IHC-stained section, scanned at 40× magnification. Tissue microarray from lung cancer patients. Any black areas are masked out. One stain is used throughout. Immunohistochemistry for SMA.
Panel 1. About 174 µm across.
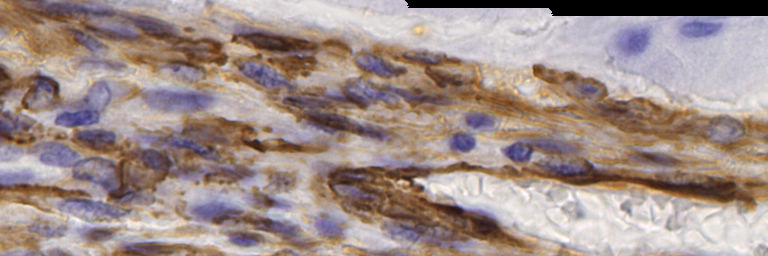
This field shows stromal tissue.
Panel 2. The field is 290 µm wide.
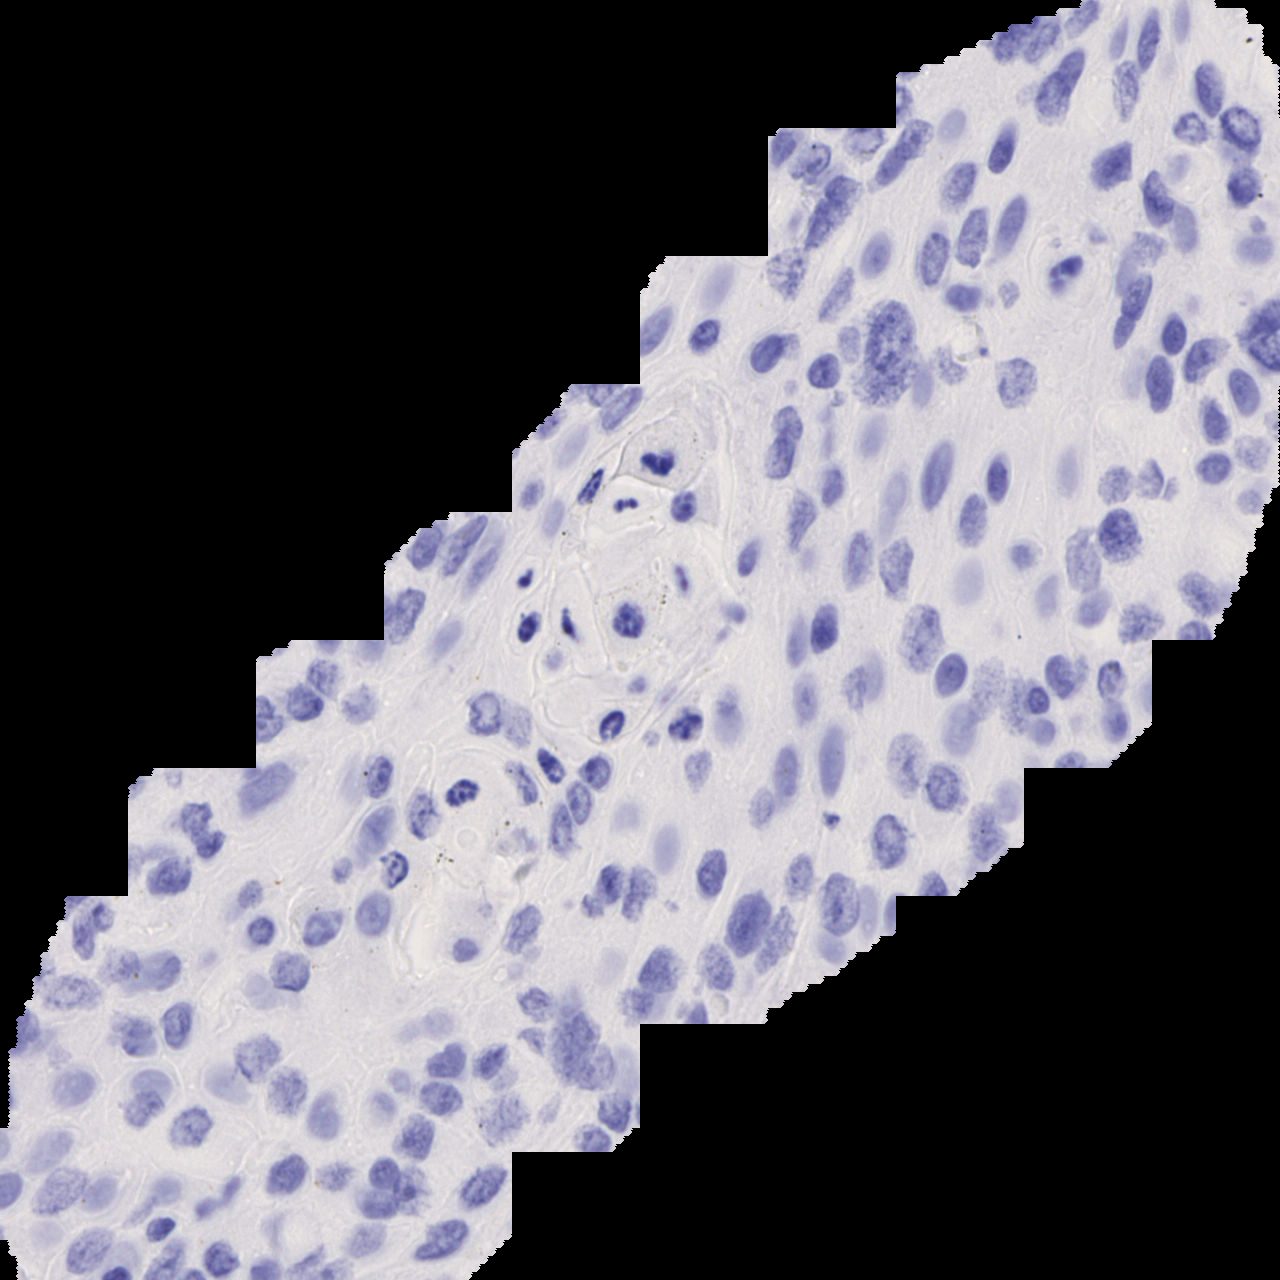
Predominantly tumor cells.
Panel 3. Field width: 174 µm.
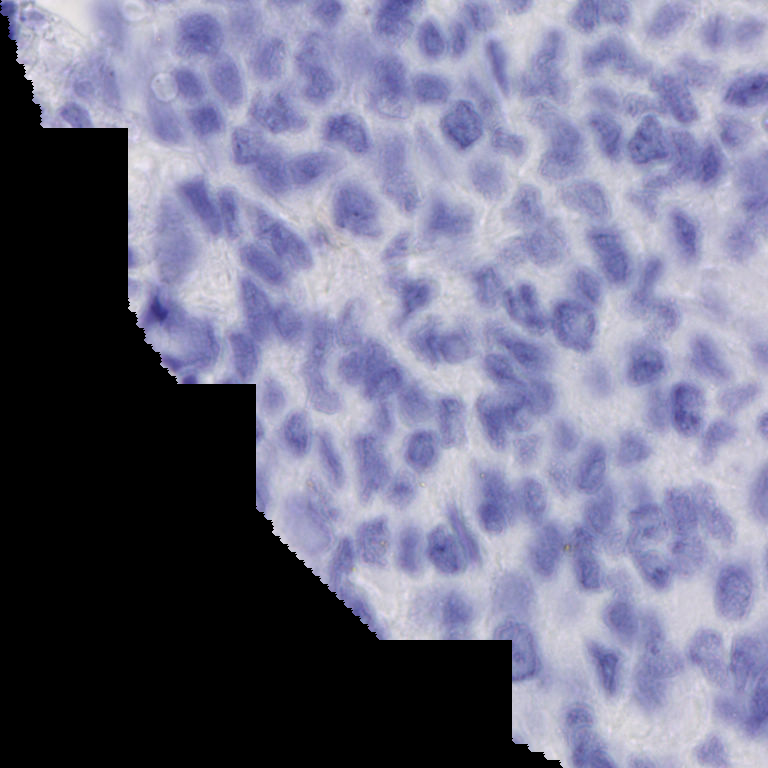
The field consists mainly of tumor cells.